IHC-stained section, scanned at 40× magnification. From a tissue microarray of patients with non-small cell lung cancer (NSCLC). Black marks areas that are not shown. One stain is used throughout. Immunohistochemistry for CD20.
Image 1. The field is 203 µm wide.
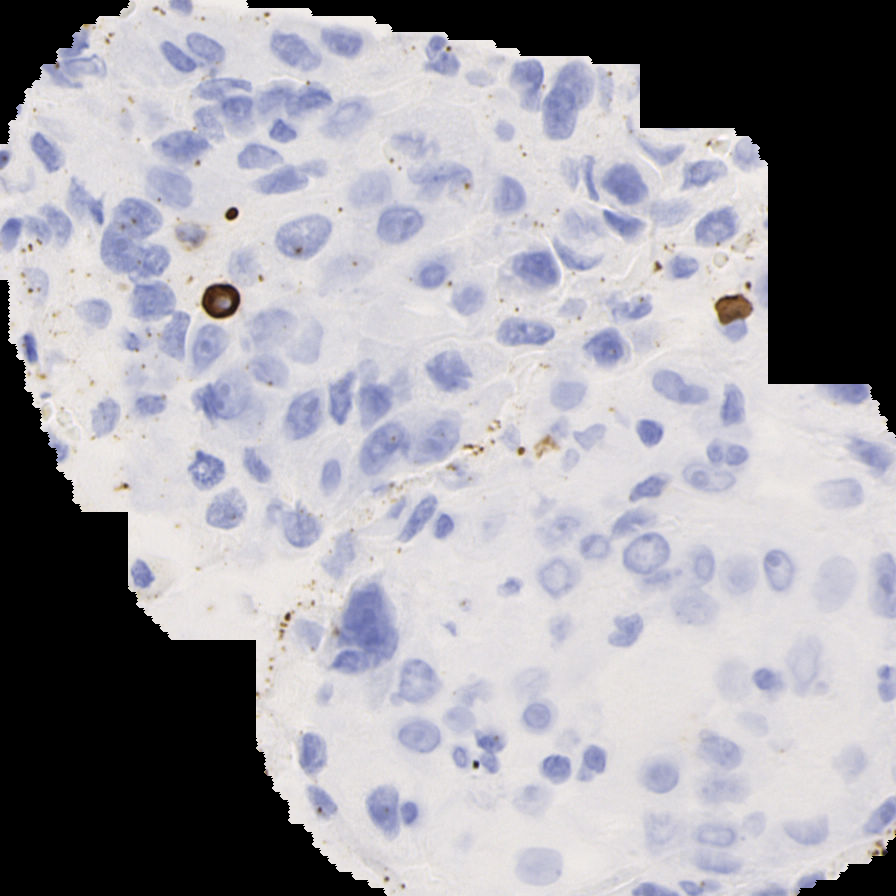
Tissue type: tumor cells.
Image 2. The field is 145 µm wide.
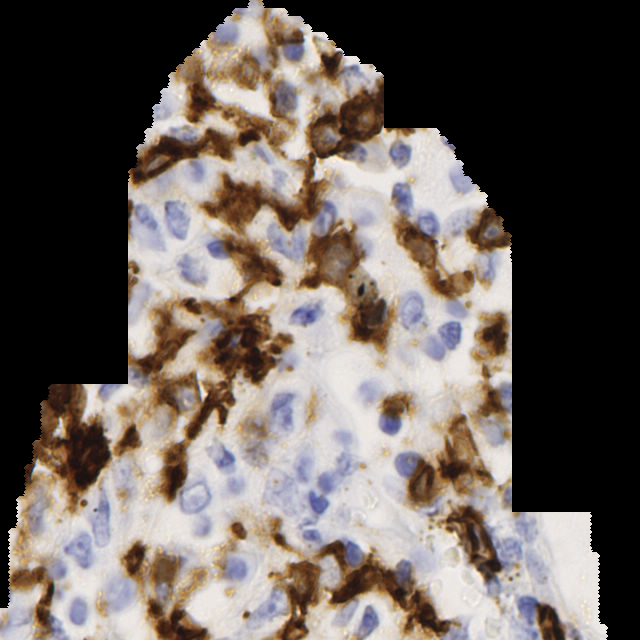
The region was marked as immune cells.
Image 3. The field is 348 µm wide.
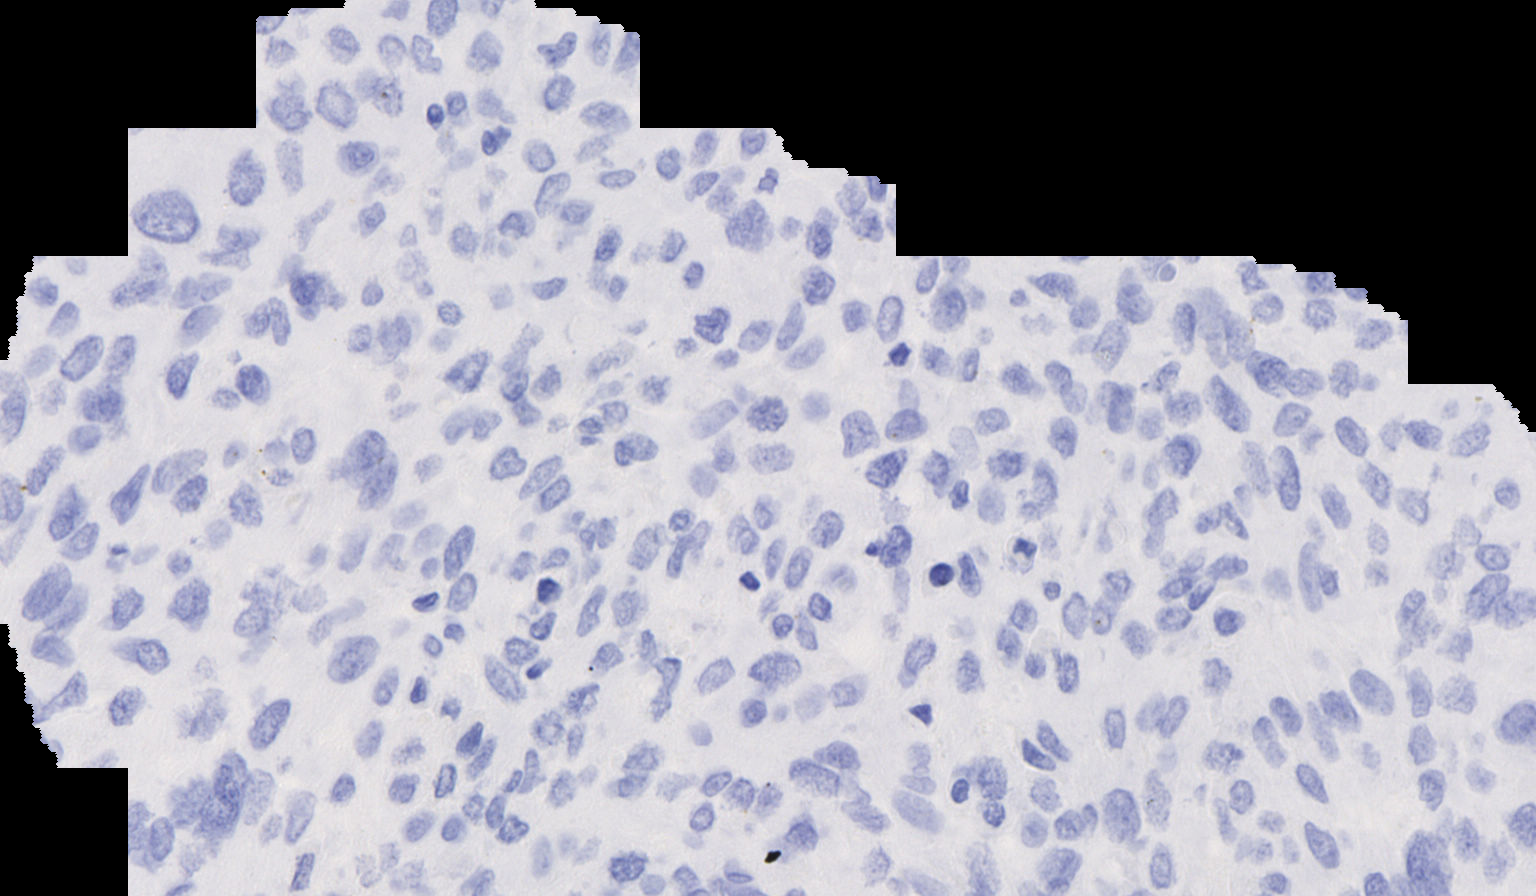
Predominantly tumor cells.